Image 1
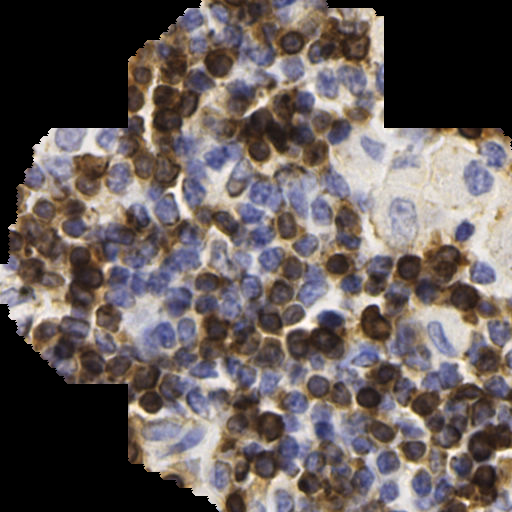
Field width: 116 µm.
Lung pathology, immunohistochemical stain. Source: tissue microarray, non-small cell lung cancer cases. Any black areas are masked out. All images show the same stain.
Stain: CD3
Tissue: immune cells
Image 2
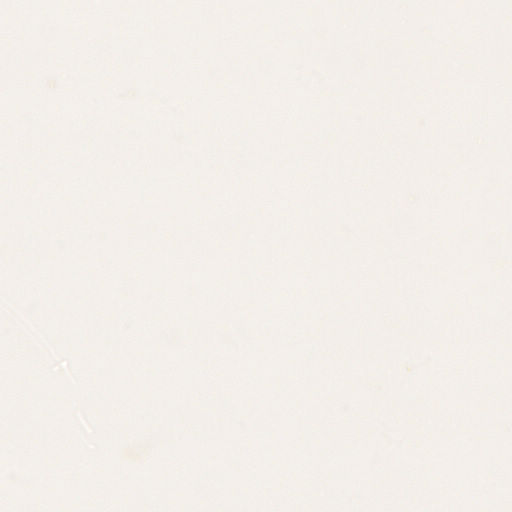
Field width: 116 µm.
Tissue: background